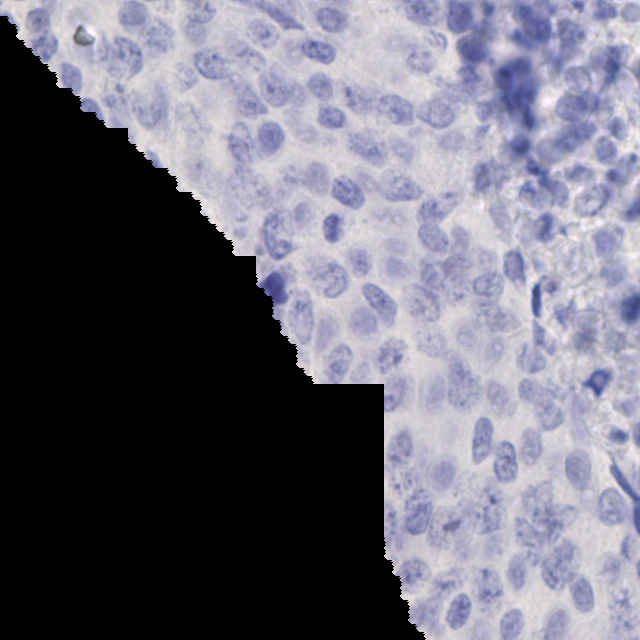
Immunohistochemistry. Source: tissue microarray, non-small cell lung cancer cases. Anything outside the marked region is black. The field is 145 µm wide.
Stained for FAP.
This field shows tumor.